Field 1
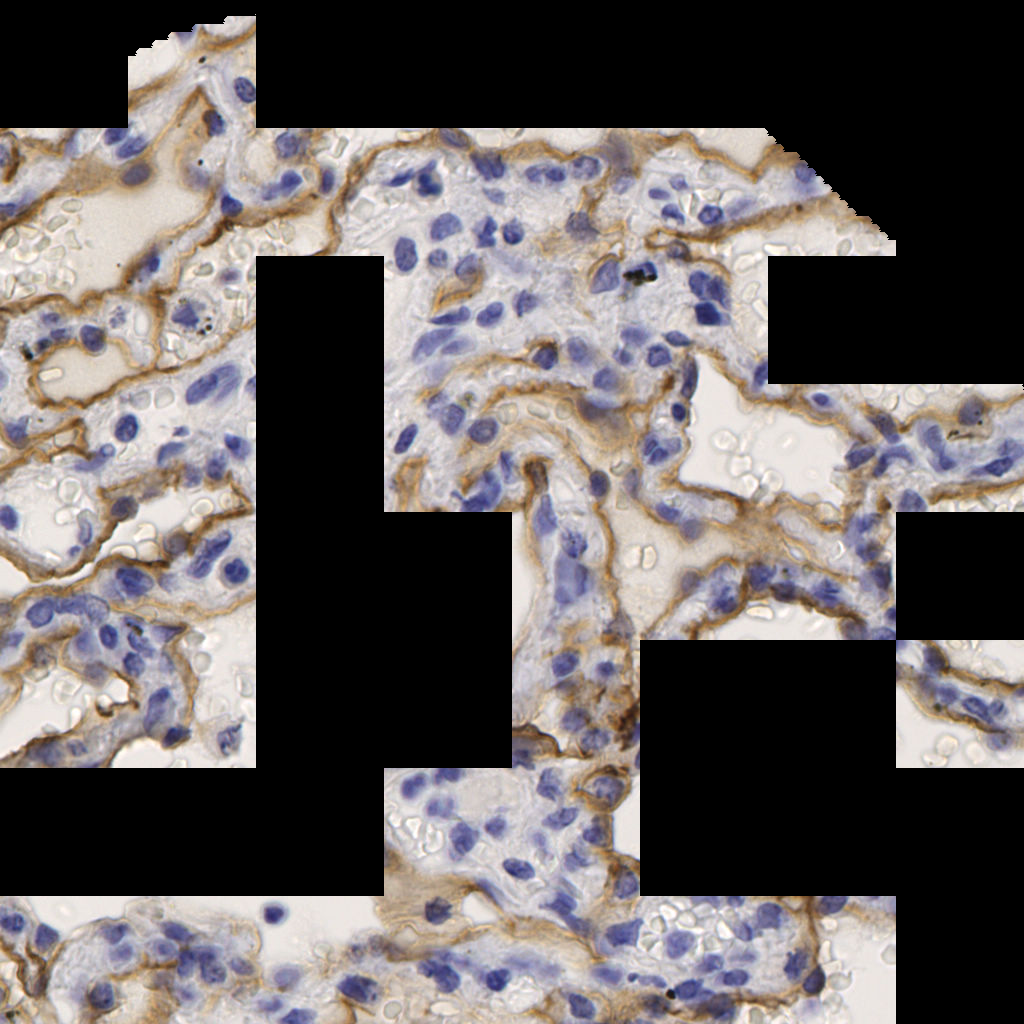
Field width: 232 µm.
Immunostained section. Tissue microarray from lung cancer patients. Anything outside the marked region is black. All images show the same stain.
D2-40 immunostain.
The field consists mainly of alveoli.
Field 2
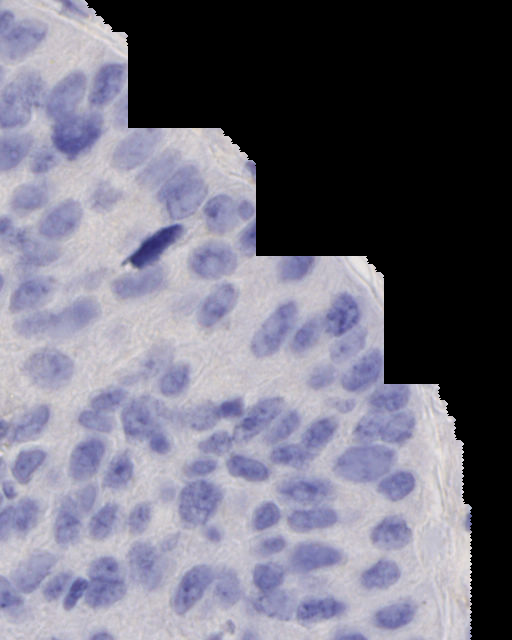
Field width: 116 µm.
Tissue type: tumor tissue.
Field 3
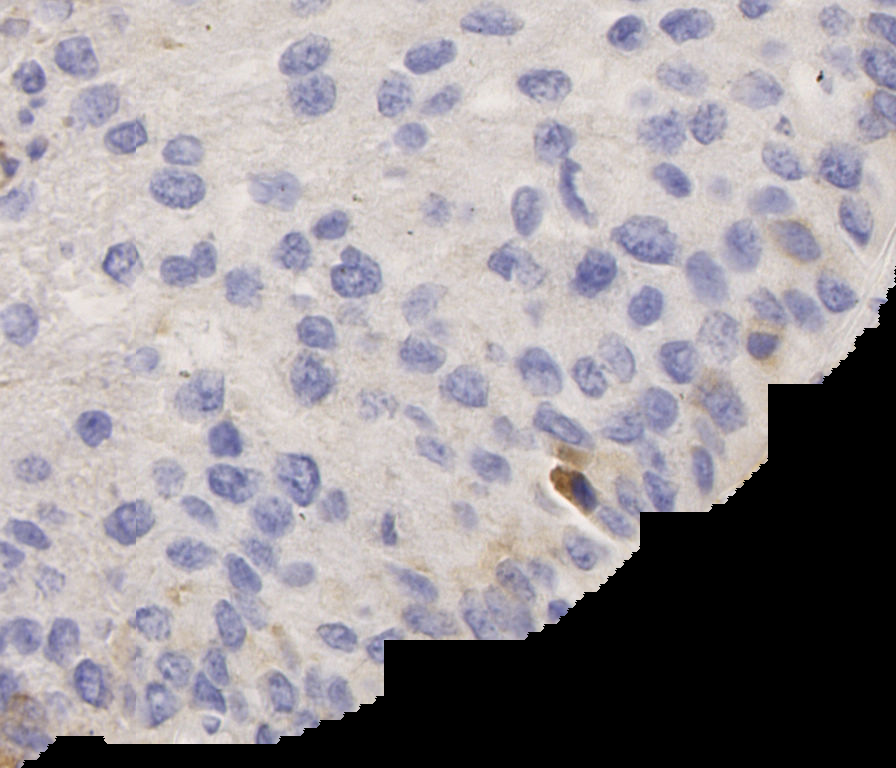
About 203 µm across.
Tumor tissue.
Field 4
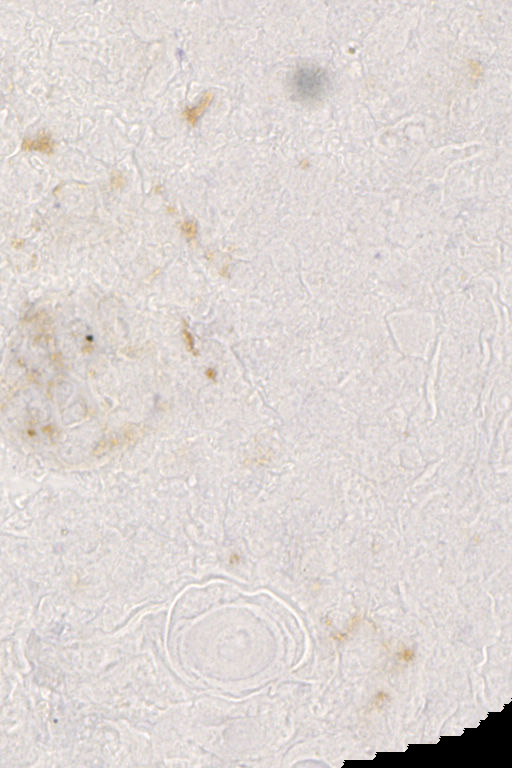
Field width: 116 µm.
Tissue type: necrotic tissue.